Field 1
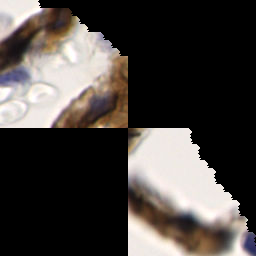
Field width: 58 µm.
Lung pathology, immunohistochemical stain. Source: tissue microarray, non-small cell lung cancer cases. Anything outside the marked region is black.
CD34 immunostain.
This field shows alveoli.
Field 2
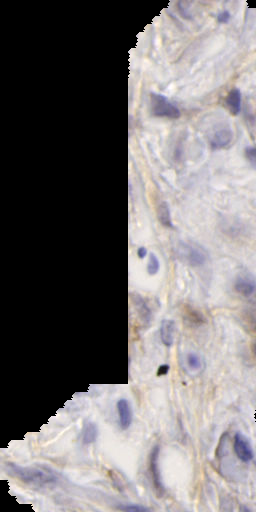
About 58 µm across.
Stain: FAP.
Tissue type: stromal tissue.
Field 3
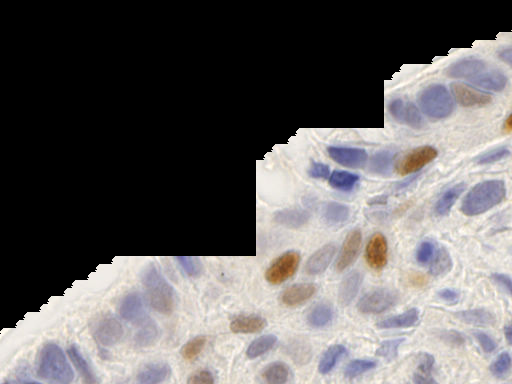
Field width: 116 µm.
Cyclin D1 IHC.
Tissue type: tumor.